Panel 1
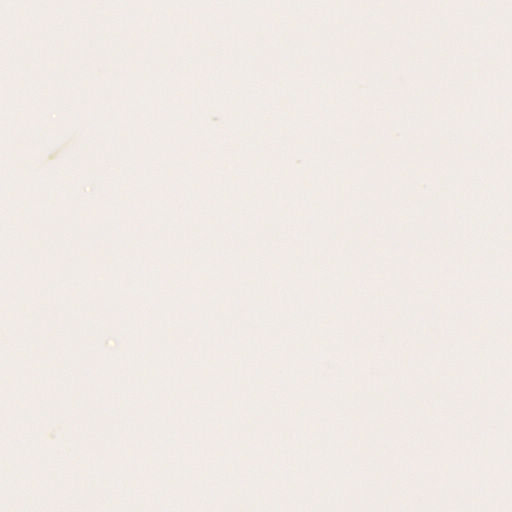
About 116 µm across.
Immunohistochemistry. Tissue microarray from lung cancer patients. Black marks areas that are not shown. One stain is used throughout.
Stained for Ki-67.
Labeled "background".
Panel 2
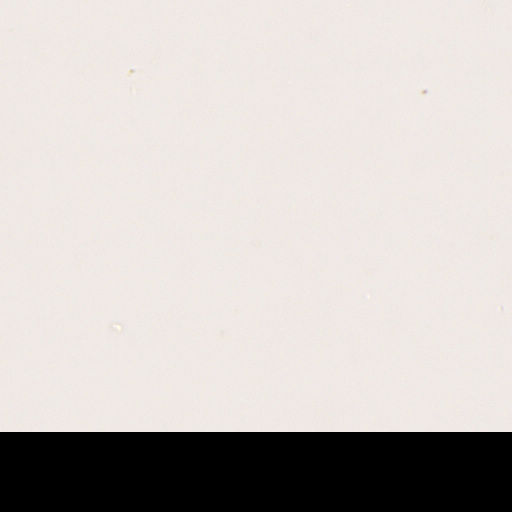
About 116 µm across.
Tissue type: background.